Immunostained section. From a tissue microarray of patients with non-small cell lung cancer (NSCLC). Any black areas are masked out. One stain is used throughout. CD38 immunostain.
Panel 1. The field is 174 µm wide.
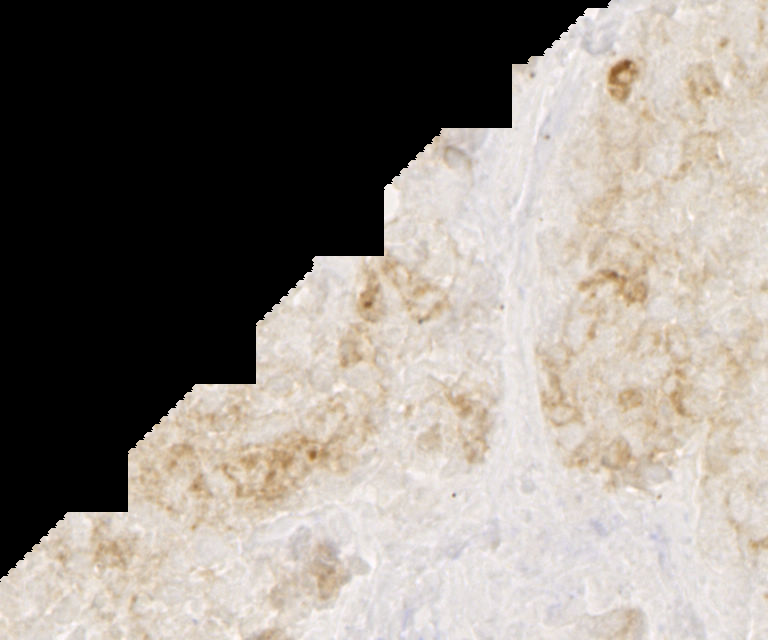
Tissue: necrosis
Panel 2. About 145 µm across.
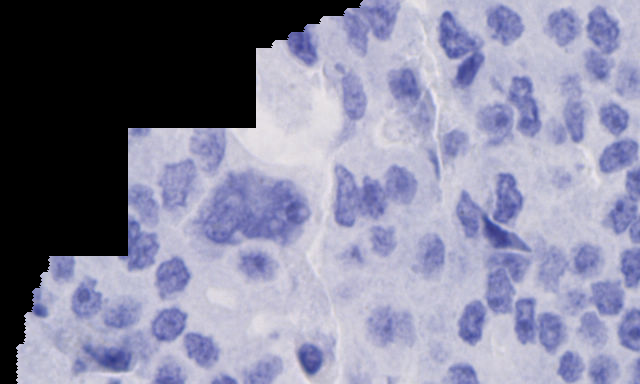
Tissue: tumor
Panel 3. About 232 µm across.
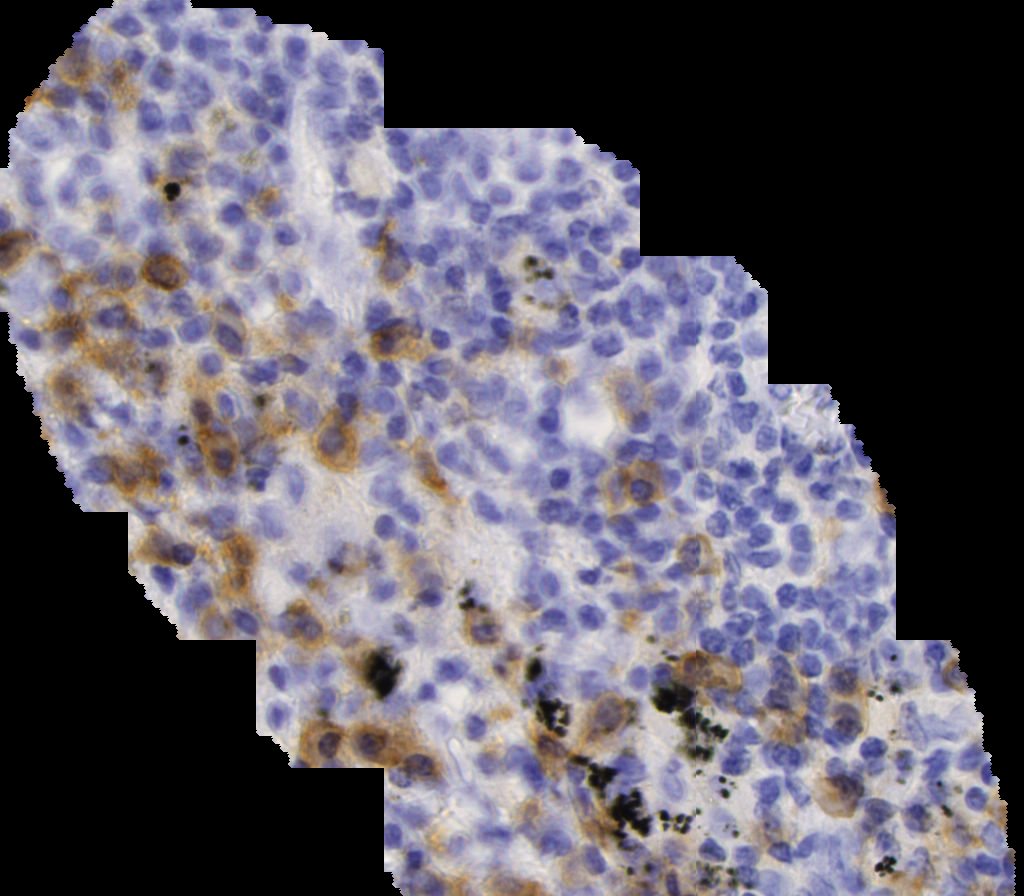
Tissue: immune cells
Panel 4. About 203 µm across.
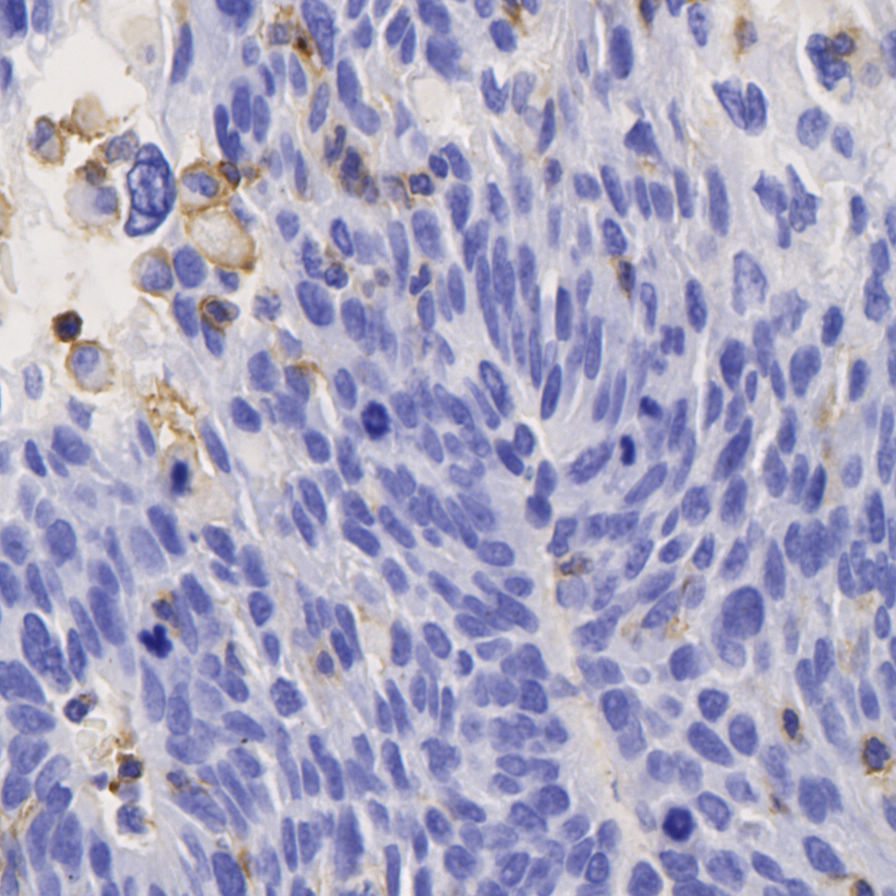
Tissue: tumor